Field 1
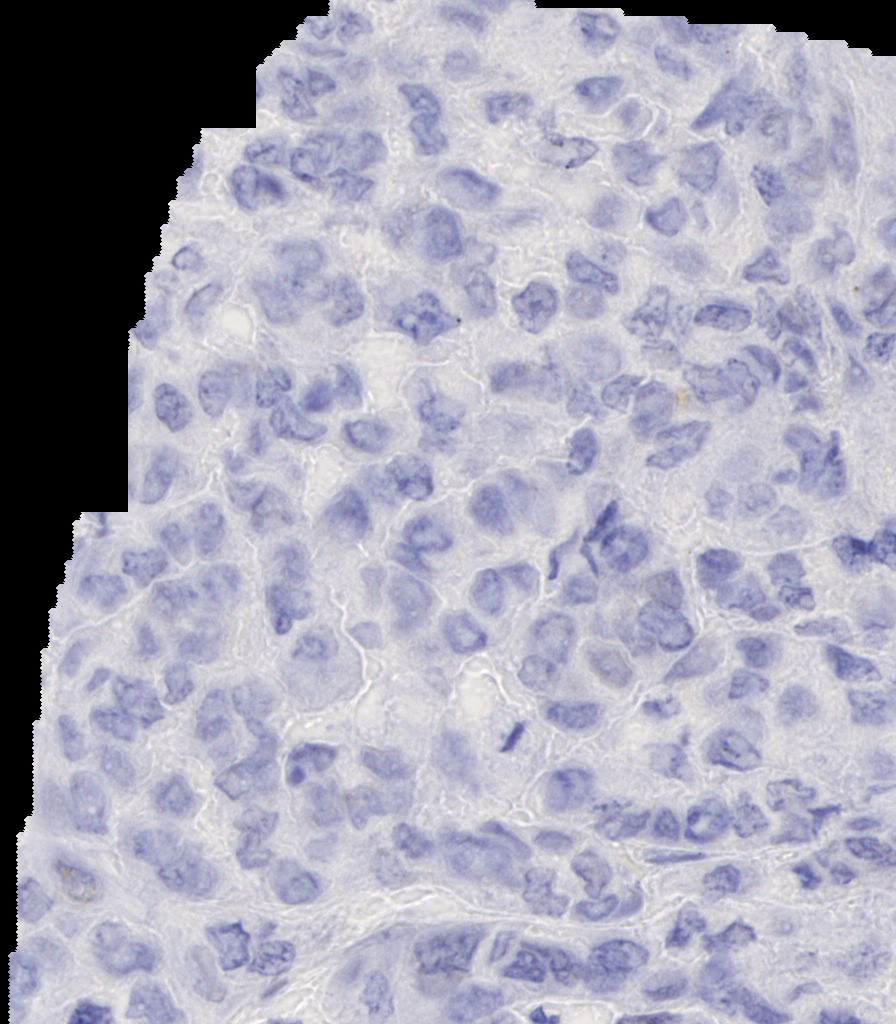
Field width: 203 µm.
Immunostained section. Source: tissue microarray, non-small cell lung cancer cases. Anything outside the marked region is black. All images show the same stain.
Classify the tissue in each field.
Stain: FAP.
Tumor.
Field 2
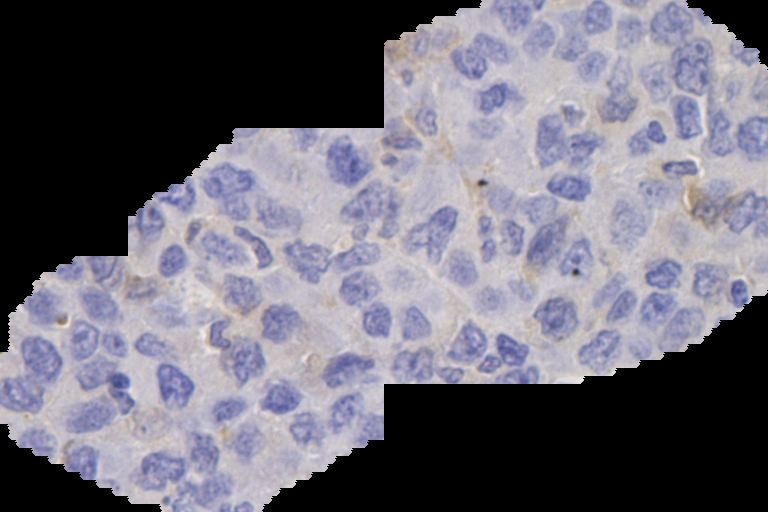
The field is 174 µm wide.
Tumor.
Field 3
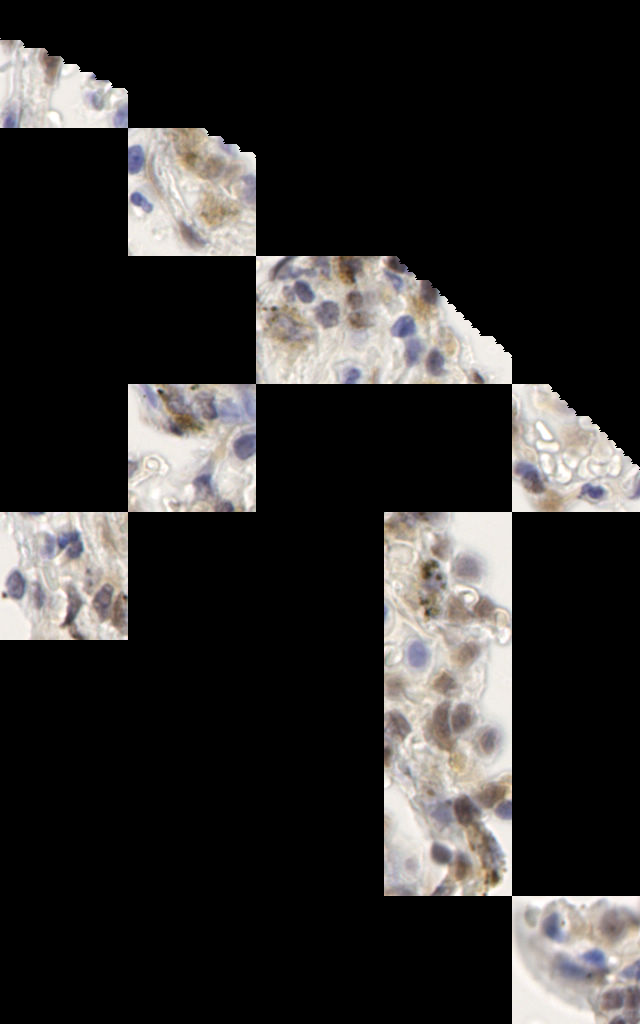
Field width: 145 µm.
Alveolar tissue.